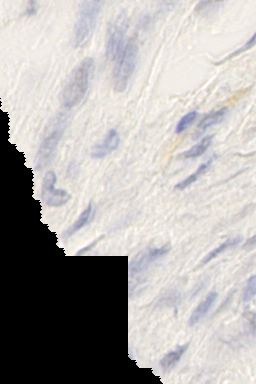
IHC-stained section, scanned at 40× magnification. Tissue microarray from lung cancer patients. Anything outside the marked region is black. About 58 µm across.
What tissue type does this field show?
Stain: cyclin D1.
Stroma.